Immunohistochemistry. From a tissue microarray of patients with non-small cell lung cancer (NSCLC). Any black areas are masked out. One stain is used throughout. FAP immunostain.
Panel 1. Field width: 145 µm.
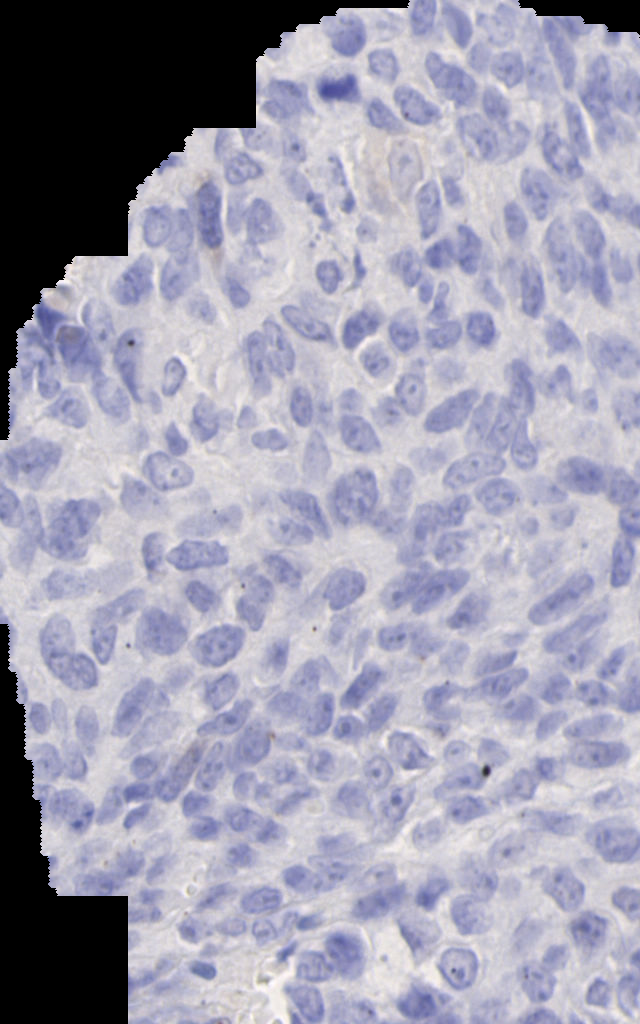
Tissue type: tumor.
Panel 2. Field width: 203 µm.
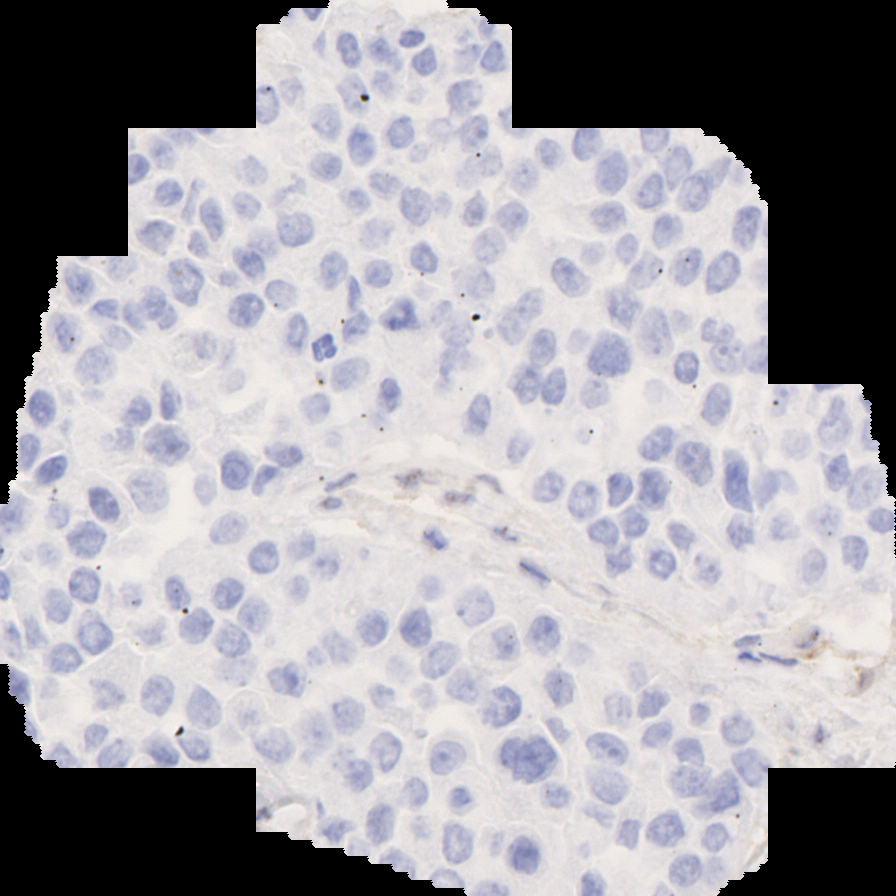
The region was marked as tumor.
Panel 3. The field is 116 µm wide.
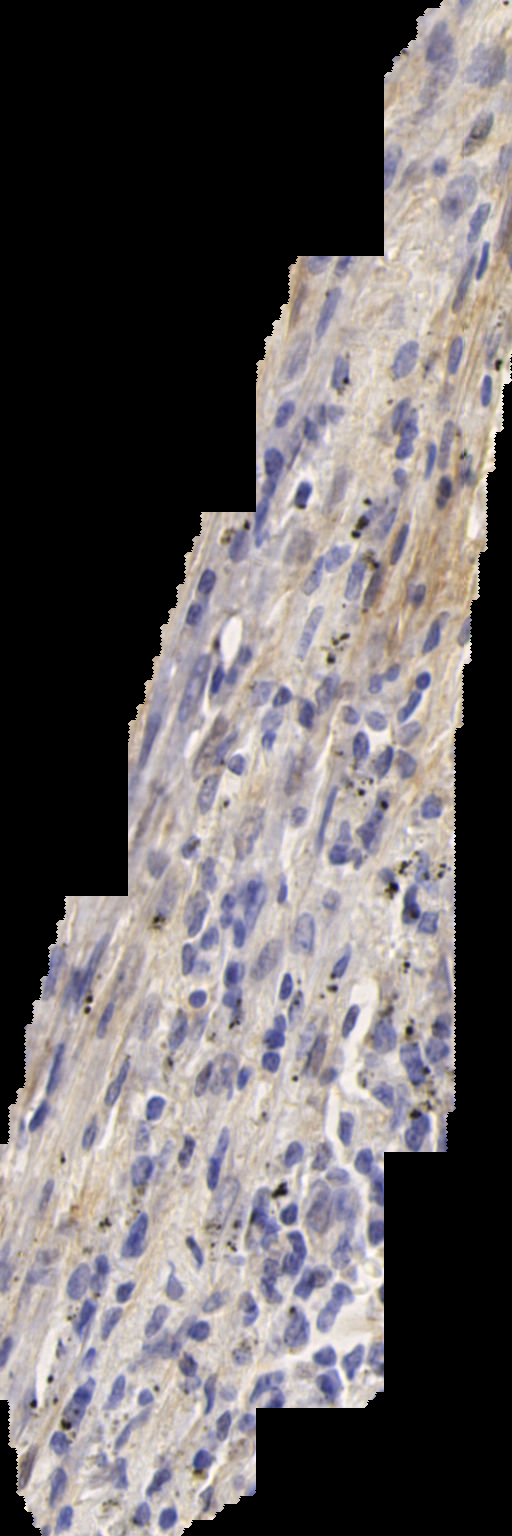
The region was marked as stroma.
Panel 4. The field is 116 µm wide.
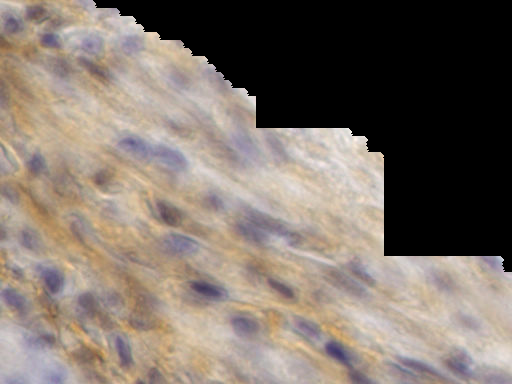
Stroma.